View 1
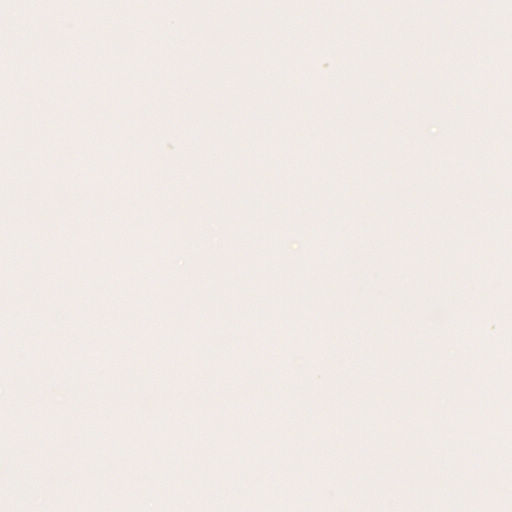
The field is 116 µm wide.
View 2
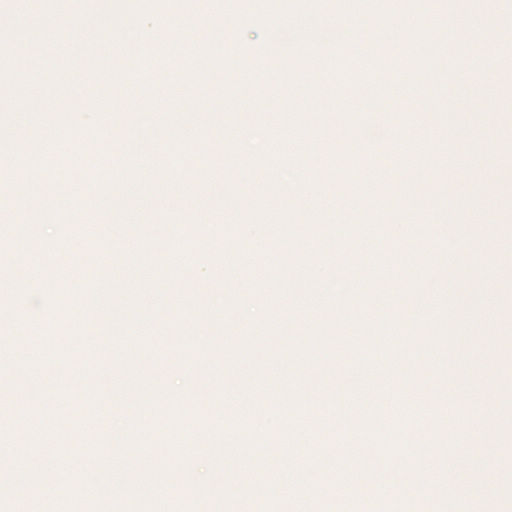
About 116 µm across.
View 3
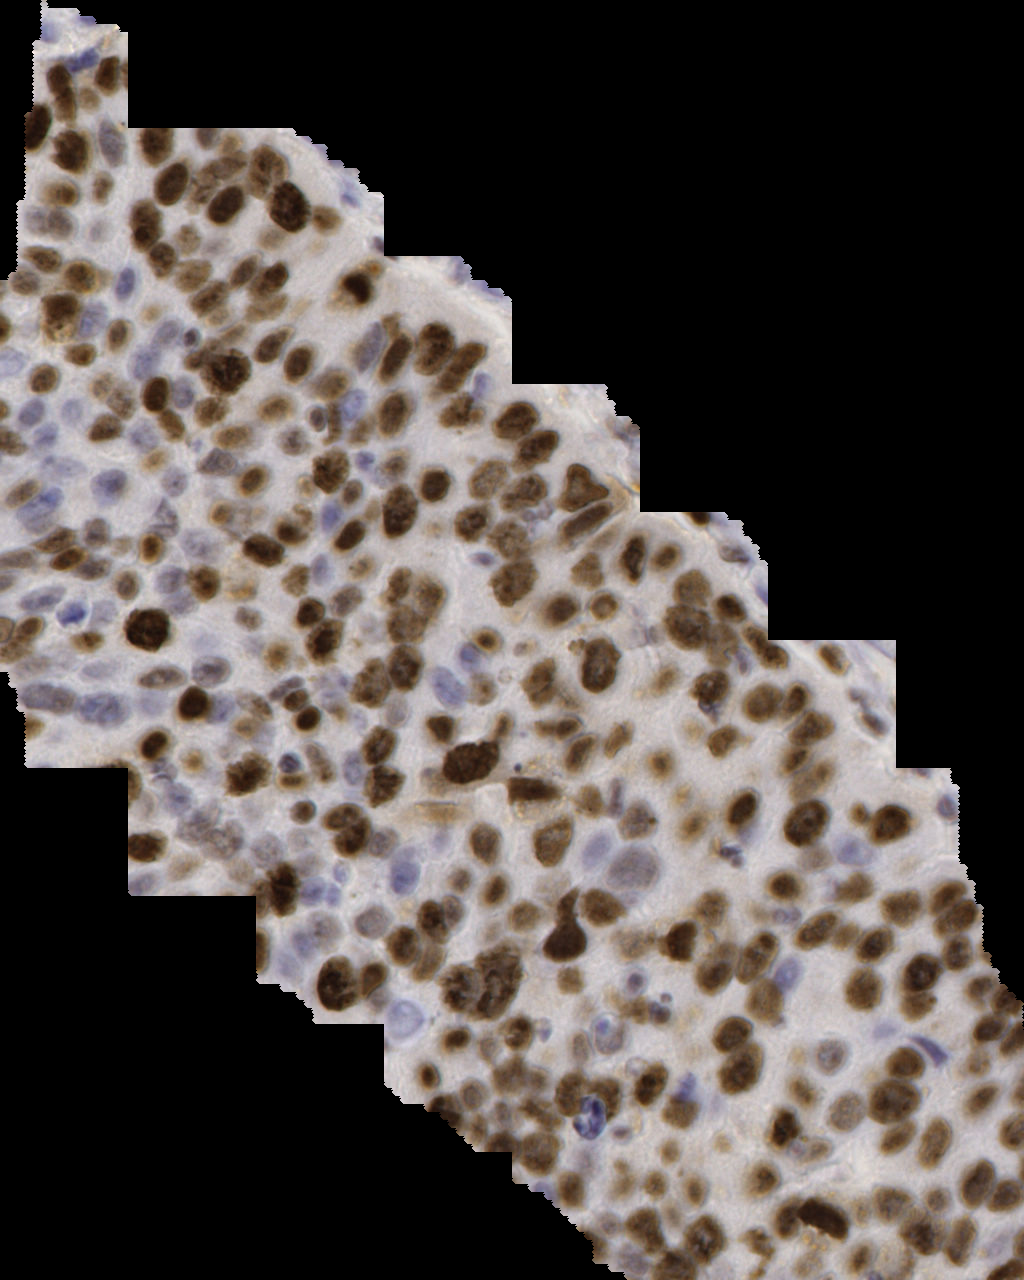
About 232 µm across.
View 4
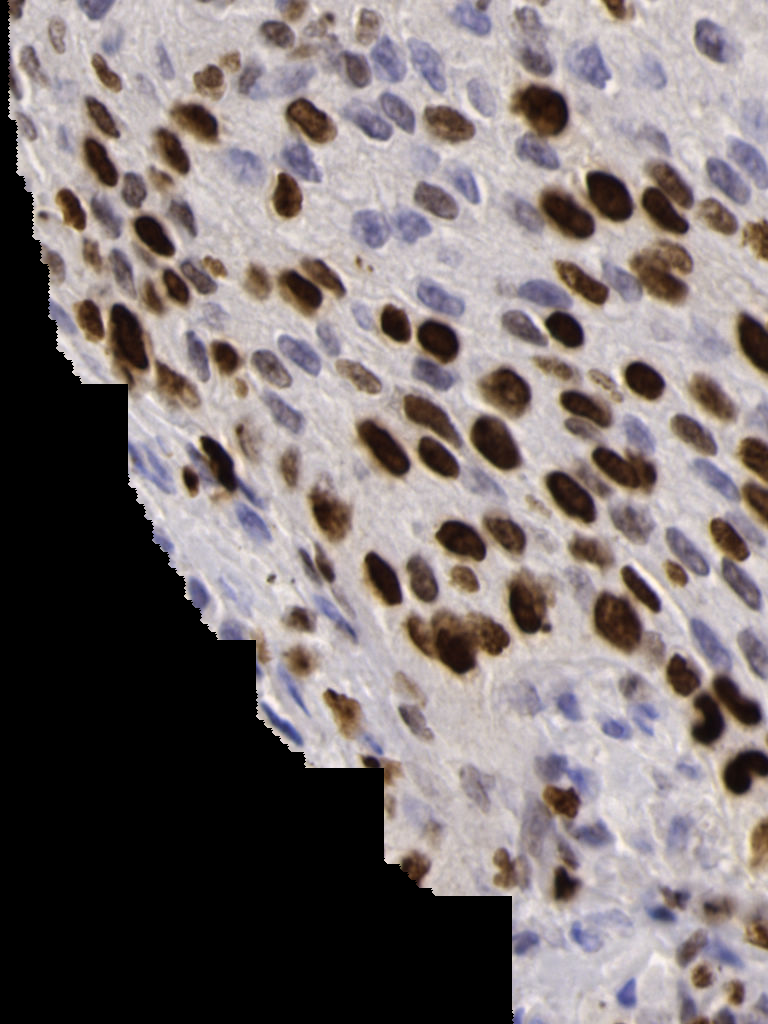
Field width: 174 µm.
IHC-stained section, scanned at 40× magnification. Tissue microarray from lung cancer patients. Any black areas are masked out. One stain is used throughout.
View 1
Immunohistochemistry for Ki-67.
Labeled "background".
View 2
Tissue type: background.
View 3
Tumor cells.
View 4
This field shows tumor cells.